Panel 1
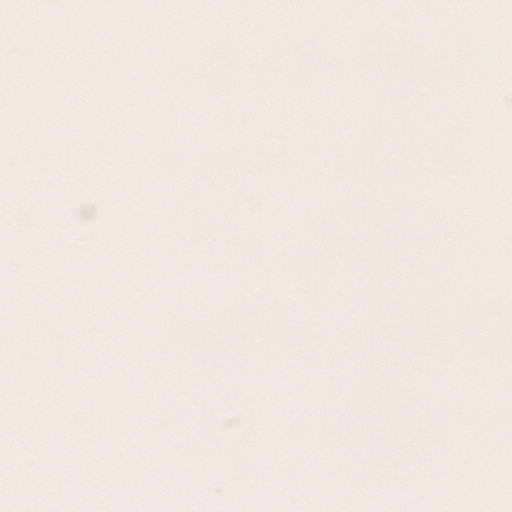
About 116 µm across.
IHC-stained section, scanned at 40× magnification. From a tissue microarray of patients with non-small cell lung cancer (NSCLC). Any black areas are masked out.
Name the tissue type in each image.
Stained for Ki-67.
Background.
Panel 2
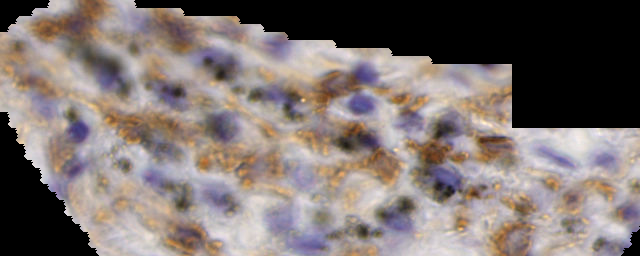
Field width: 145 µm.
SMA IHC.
Stromal tissue.